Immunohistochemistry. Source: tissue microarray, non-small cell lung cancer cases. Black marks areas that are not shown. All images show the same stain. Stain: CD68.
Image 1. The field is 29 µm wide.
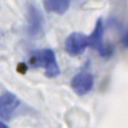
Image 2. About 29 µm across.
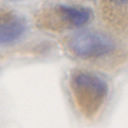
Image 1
Tissue: alveoli
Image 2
Tissue: alveoli